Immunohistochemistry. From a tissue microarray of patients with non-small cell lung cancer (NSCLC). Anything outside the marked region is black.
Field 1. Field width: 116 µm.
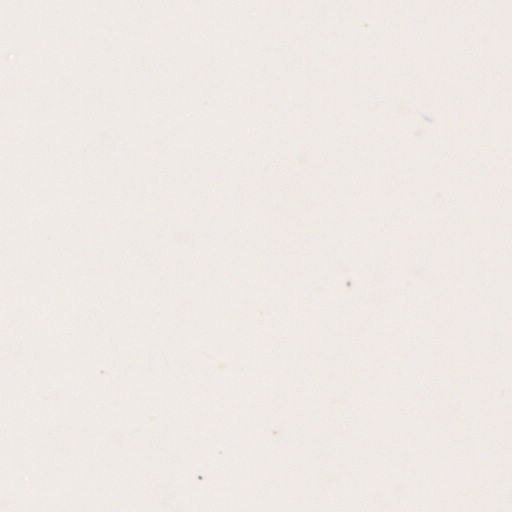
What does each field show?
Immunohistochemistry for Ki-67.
Background.
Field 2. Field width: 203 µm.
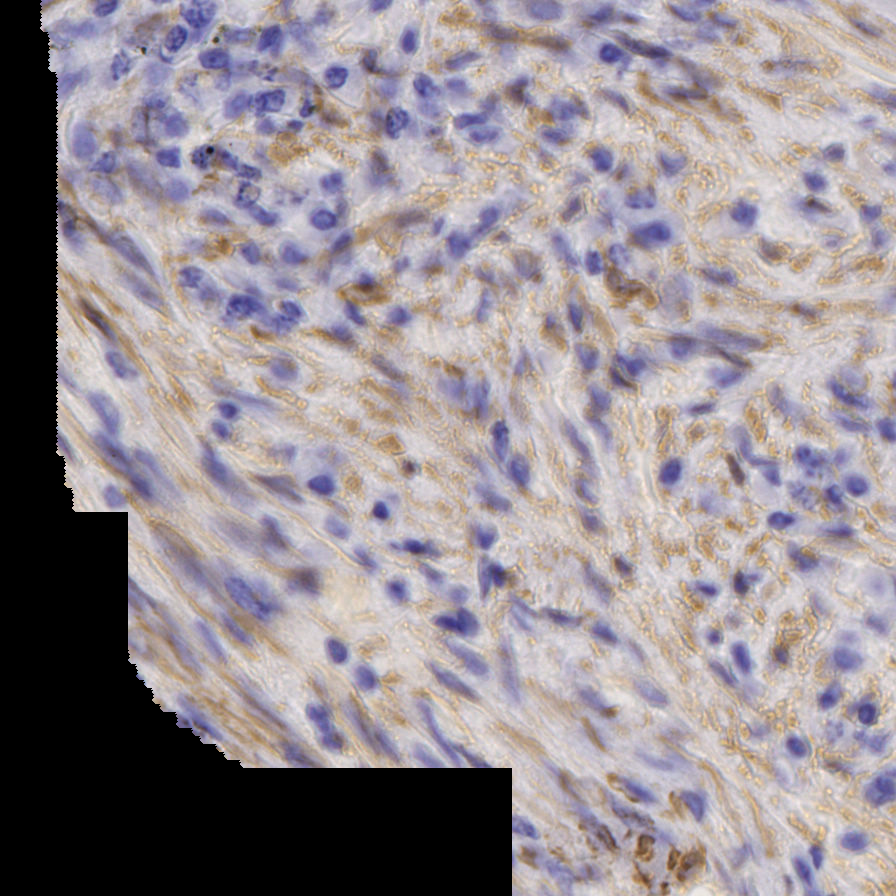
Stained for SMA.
Stromal tissue.
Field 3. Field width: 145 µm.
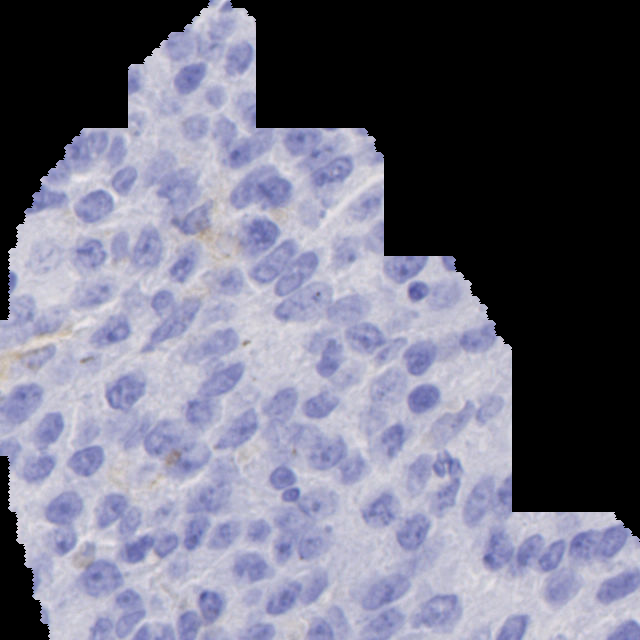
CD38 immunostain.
Tumor cells.